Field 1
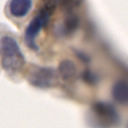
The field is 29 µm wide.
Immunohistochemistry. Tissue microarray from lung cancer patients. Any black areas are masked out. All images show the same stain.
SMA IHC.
Tissue type: alveolar tissue.
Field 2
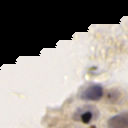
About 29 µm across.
Predominantly alveolar tissue.
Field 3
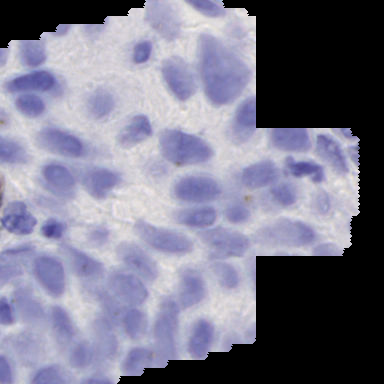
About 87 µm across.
The field consists mainly of tumor tissue.